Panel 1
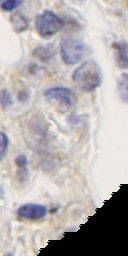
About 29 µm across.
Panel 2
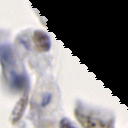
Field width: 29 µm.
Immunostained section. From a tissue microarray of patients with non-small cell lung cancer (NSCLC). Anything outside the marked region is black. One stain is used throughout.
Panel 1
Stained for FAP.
Predominantly alveolar tissue.
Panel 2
Tissue type: alveolar tissue.